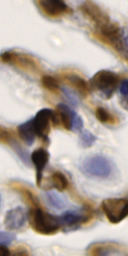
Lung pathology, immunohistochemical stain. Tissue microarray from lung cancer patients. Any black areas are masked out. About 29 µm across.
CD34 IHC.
The field consists mainly of alveolar tissue.